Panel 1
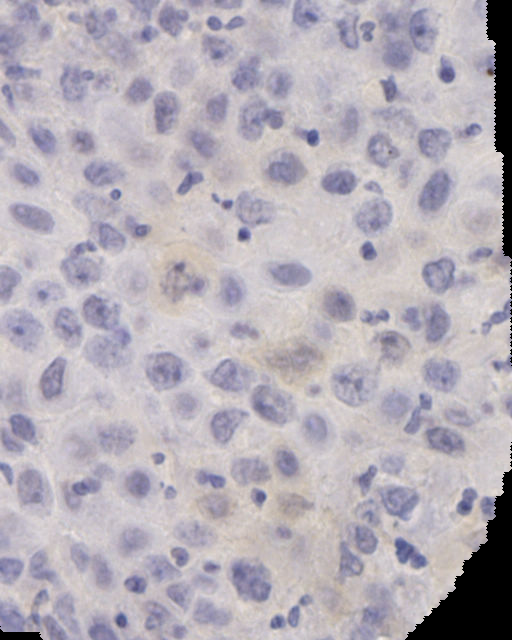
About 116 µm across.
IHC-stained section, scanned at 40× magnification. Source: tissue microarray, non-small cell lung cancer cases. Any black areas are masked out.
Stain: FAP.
{"tissue": "tumor"}
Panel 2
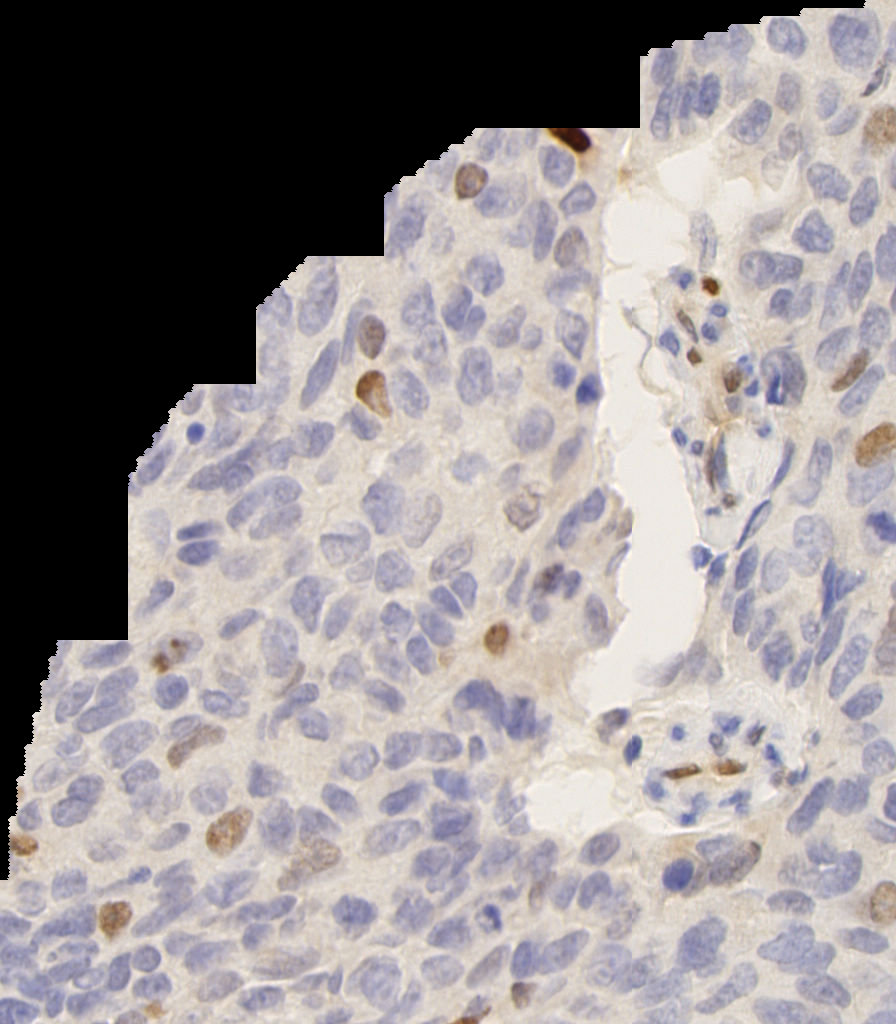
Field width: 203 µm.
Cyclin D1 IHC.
{"tissue": "tumor"}
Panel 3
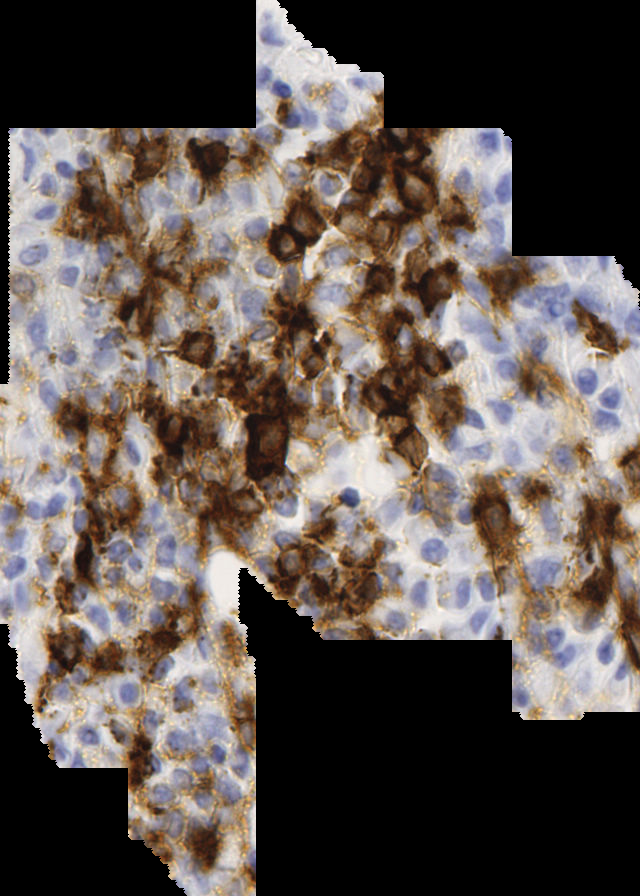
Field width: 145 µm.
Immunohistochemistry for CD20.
{"tissue": "immune cells"}
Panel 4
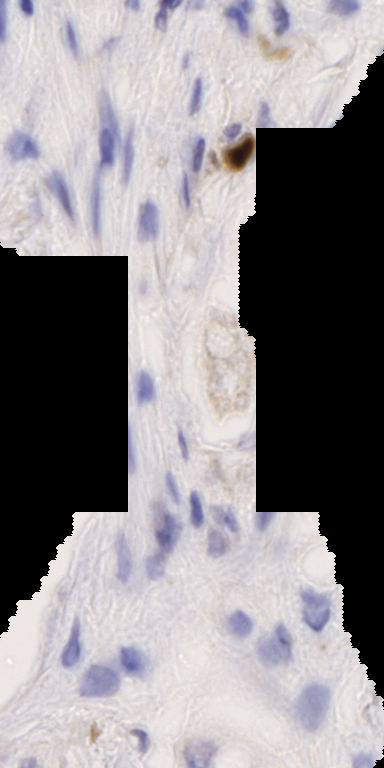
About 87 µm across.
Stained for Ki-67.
{"tissue": "stroma"}
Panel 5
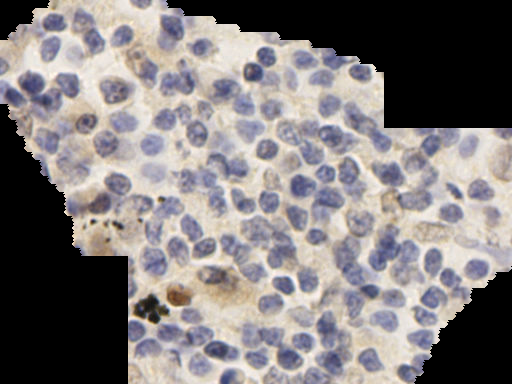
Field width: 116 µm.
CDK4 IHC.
{"tissue": "immune cells"}
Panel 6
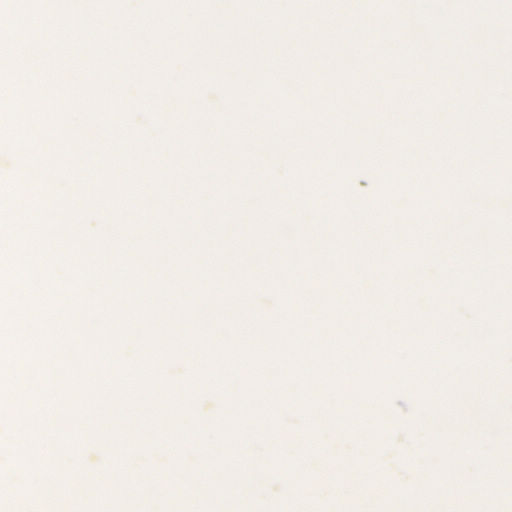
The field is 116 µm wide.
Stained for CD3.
{"tissue": "background"}